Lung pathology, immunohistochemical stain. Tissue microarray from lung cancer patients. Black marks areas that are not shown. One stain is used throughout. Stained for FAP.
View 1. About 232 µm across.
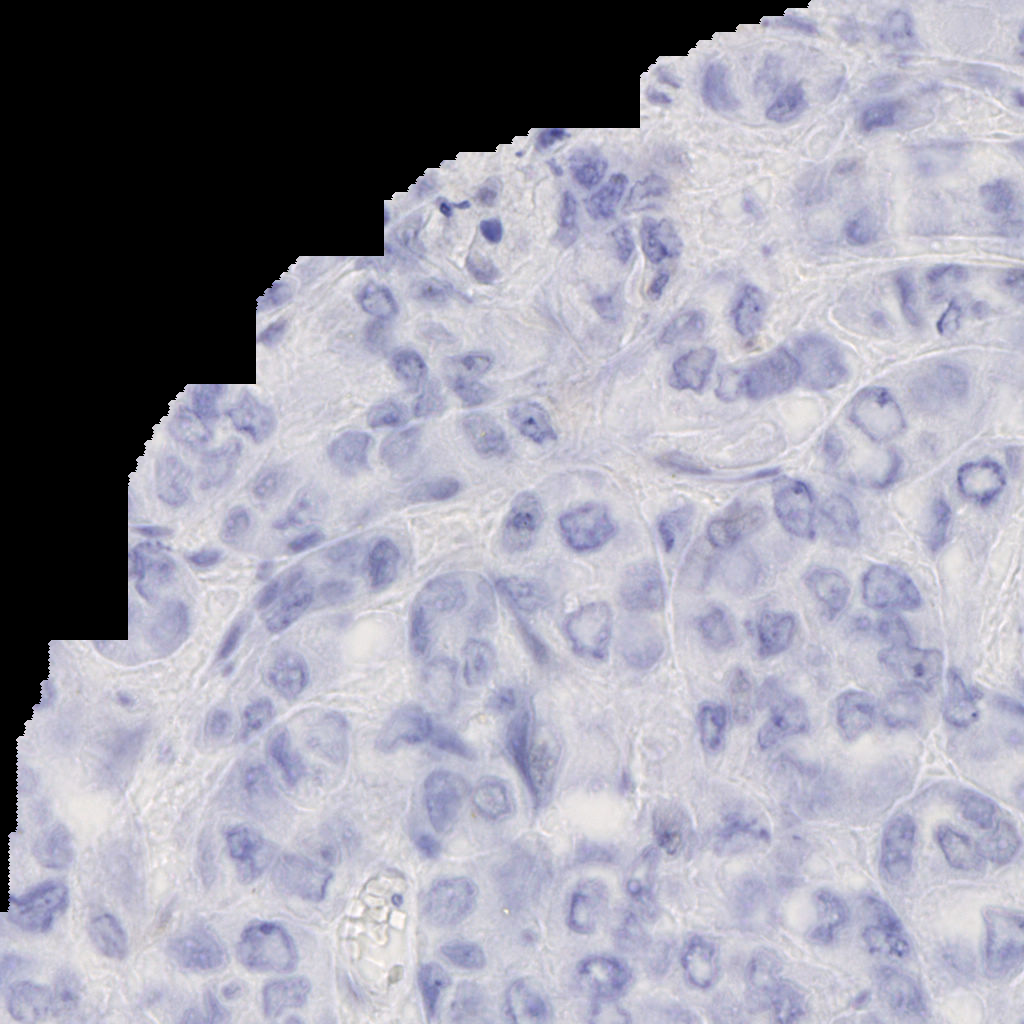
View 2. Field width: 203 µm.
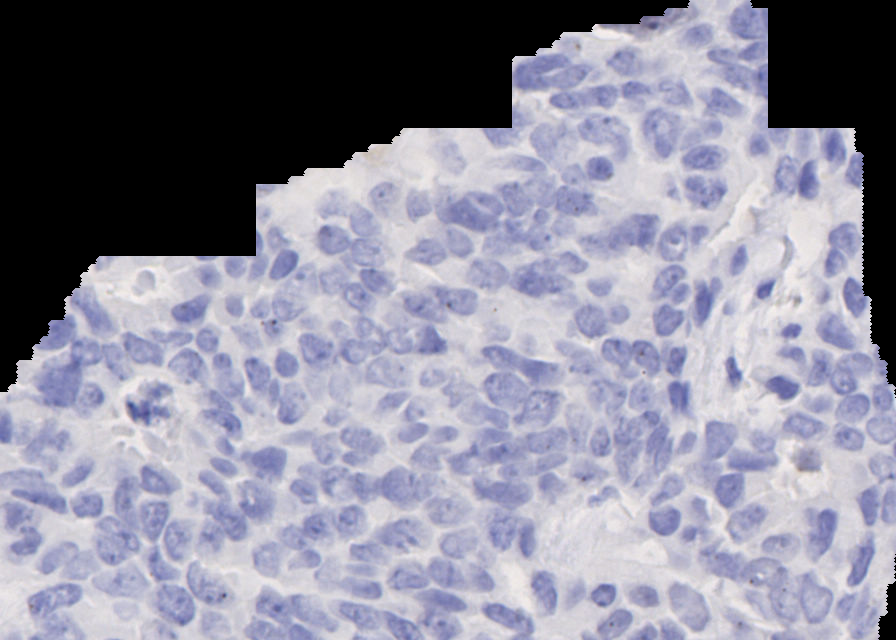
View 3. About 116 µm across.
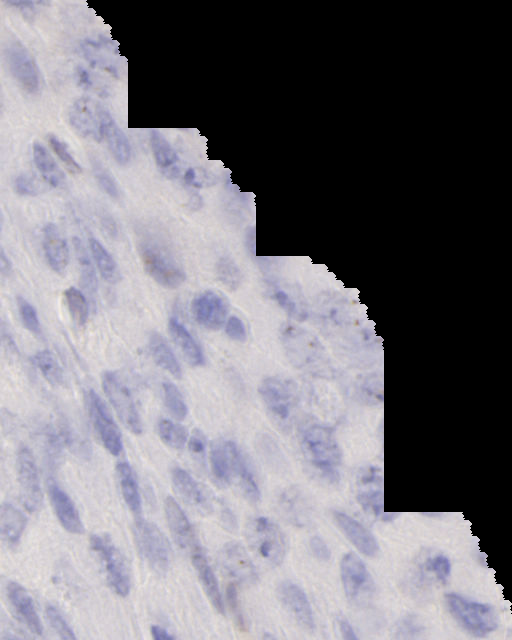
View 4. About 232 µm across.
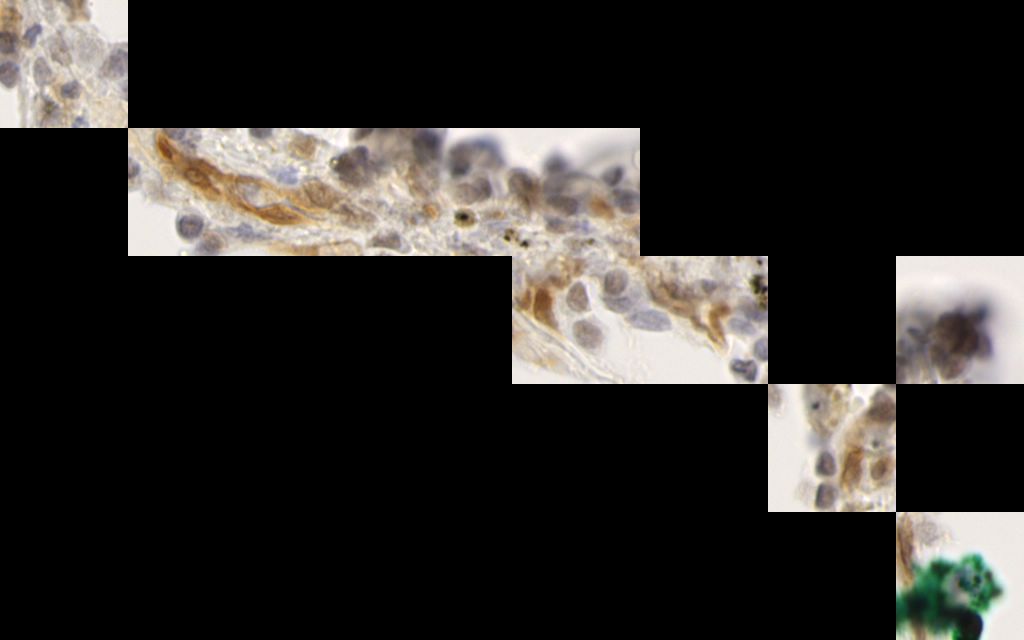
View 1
Tissue: tumor
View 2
Tissue: tumor
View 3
Tissue: stroma
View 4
Tissue: alveoli